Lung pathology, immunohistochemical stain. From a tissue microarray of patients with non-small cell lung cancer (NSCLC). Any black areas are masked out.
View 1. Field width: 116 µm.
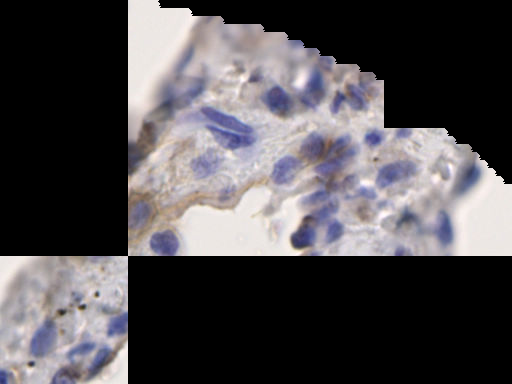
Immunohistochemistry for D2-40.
The field consists mainly of alveolar tissue.
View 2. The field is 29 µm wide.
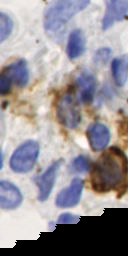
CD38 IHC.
The field consists mainly of alveolar tissue.
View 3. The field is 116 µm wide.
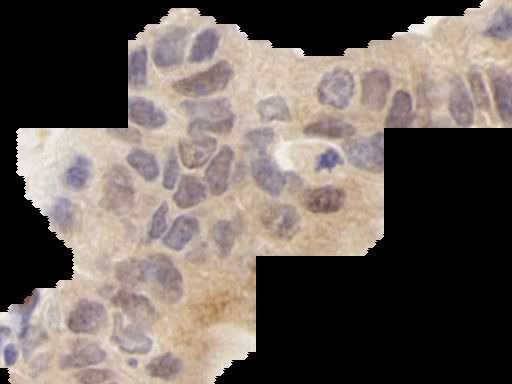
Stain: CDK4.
The field consists mainly of tumor cells.